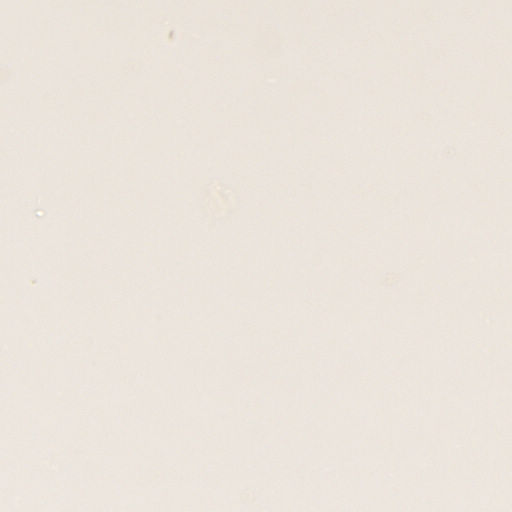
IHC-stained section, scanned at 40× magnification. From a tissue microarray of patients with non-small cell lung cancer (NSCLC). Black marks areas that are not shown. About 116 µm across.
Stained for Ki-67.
Labeled "background".